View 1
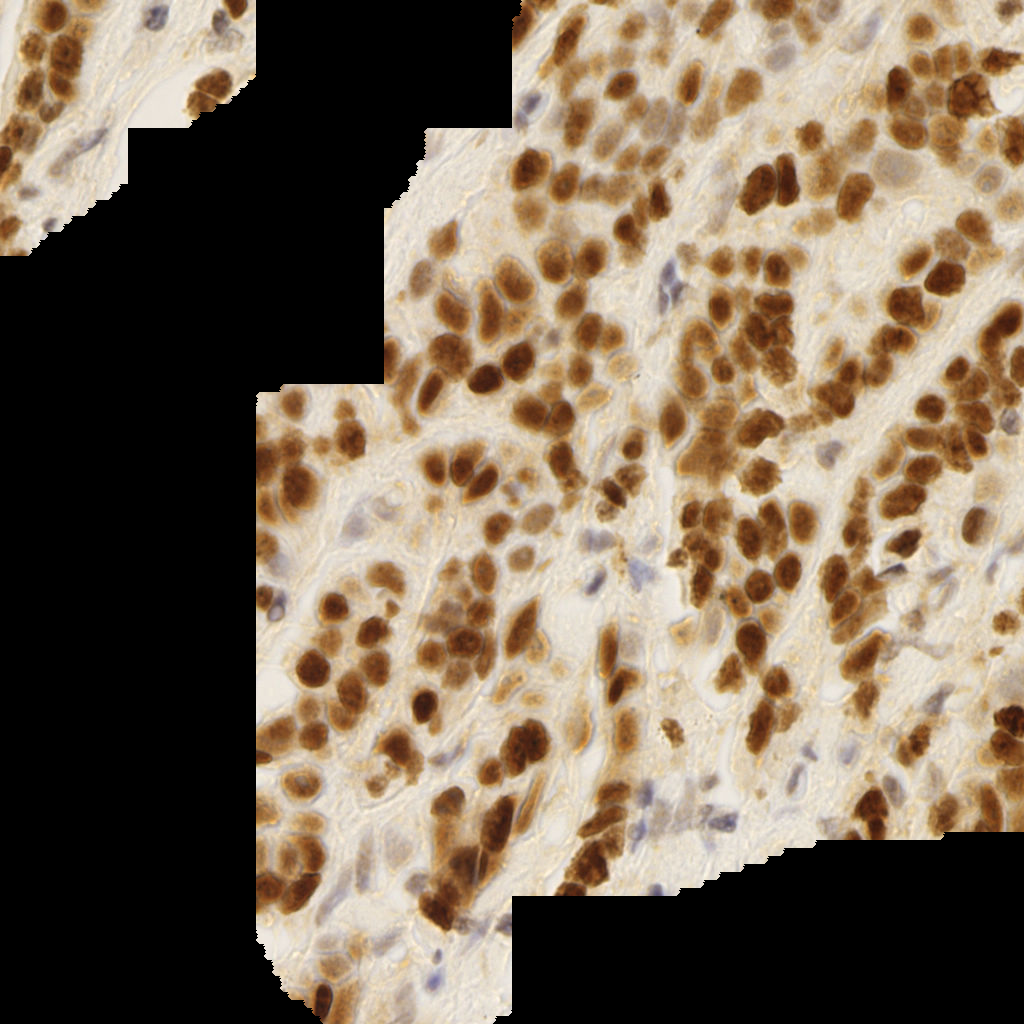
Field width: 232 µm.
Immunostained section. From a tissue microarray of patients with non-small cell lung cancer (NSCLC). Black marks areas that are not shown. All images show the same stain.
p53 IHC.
{"tissue": "tumor"}
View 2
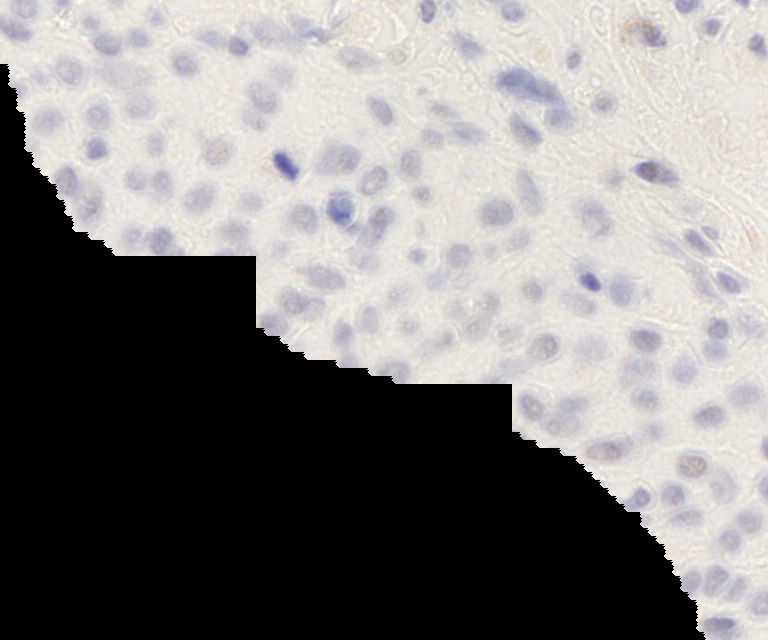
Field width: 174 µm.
{"tissue": "tumor"}
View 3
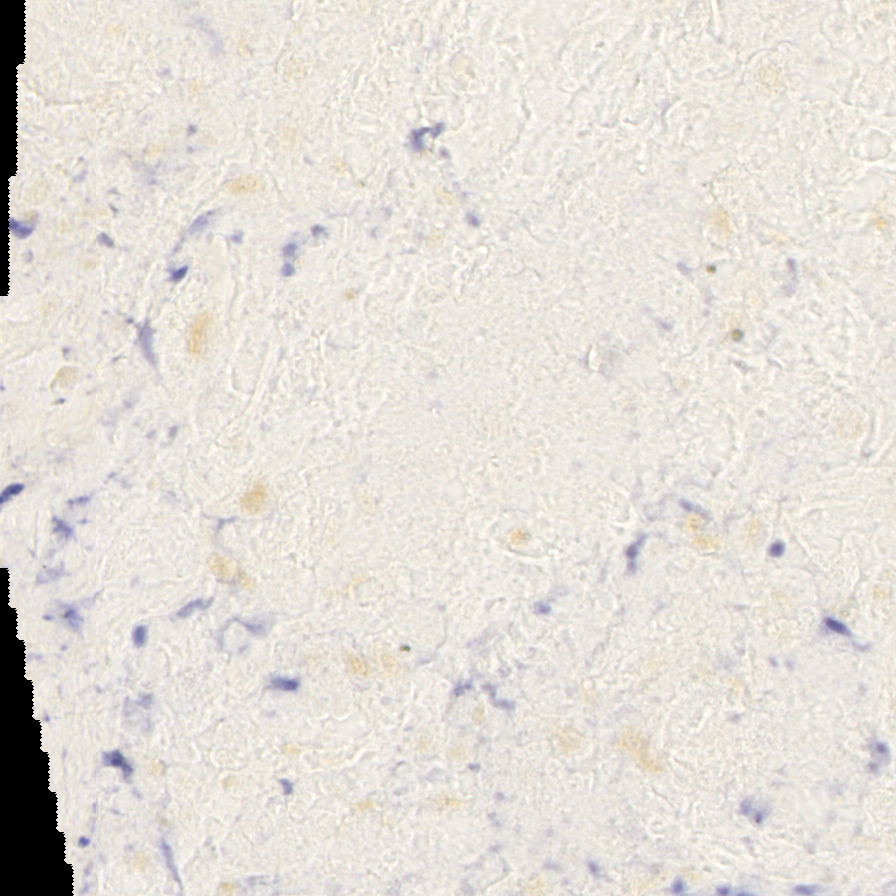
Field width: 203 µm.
{"tissue": "necrosis"}
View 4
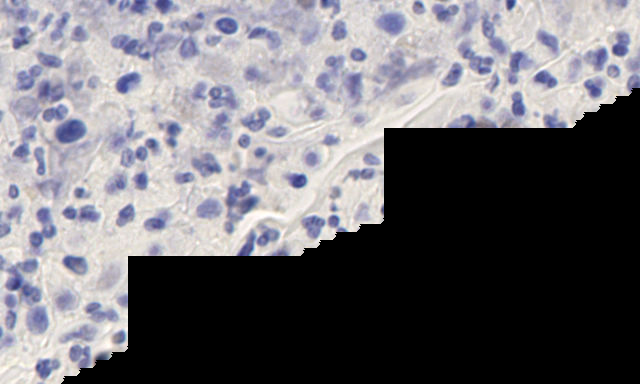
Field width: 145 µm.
{"tissue": "stroma"}